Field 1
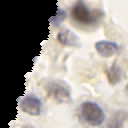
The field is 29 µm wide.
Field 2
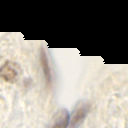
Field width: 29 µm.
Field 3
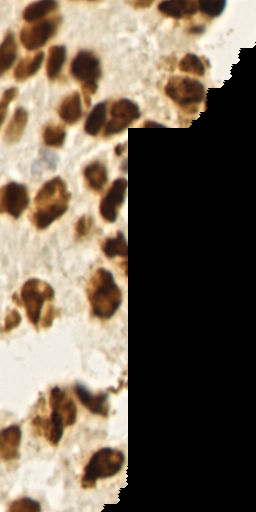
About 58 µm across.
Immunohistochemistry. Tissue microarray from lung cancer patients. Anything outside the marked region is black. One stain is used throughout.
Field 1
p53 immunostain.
Predominantly alveolar tissue.
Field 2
Predominantly alveolar tissue.
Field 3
The field consists mainly of tumor.